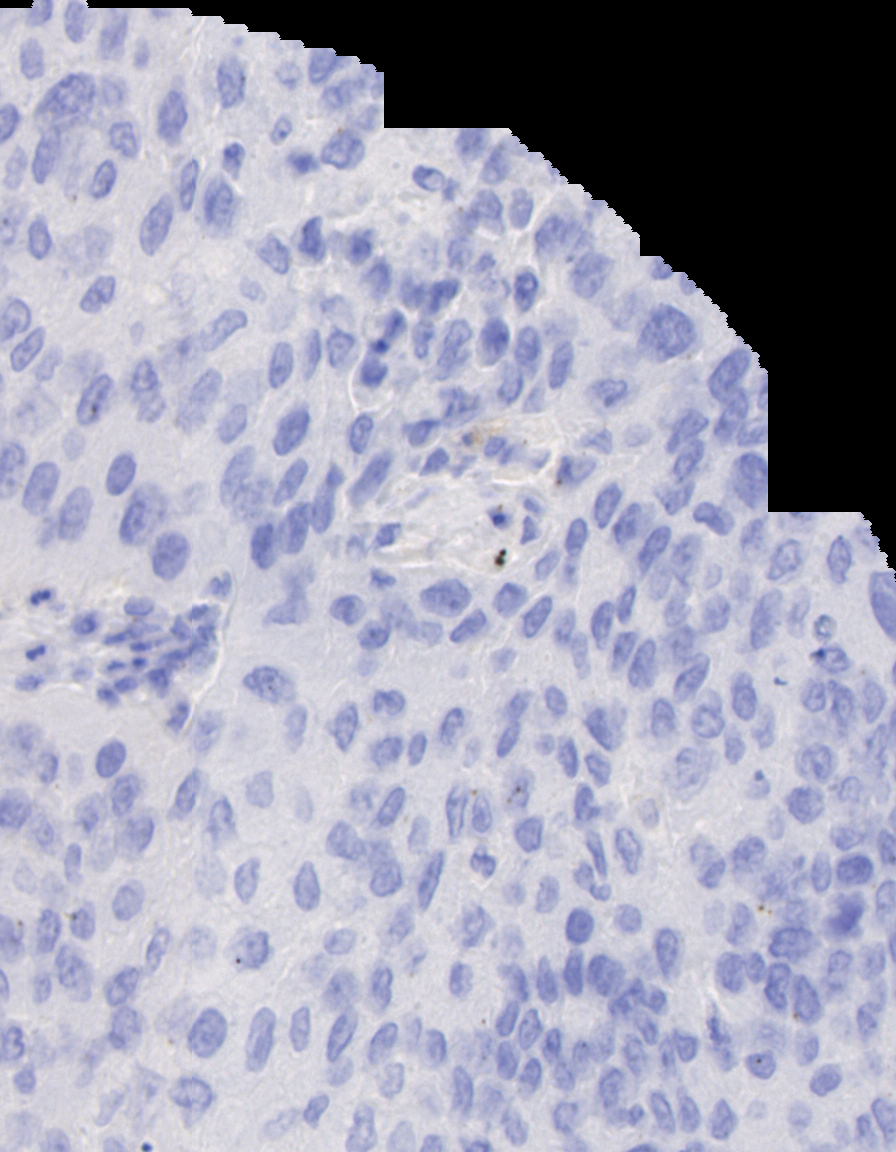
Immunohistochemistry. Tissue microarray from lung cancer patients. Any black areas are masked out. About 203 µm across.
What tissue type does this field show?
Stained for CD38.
Tumor.